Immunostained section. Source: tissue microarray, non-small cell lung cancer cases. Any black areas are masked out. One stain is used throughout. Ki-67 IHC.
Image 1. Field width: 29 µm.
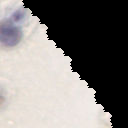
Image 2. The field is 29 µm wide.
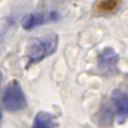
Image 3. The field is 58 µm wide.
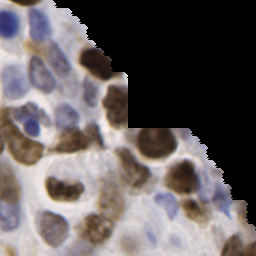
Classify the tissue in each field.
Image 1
Alveolar tissue.
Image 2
Alveolar tissue.
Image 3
Tumor cells.